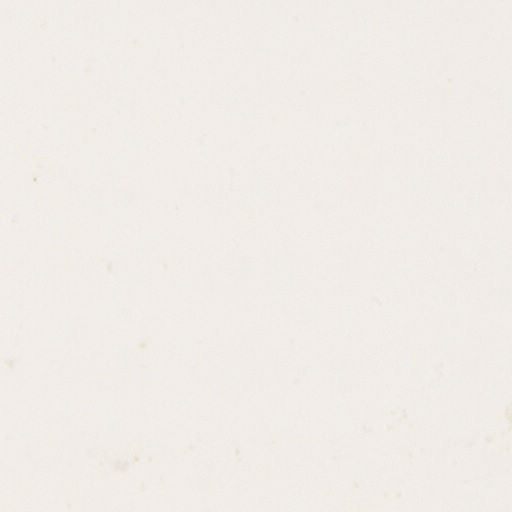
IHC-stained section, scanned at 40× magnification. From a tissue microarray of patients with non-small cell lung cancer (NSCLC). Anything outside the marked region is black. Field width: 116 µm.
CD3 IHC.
Labeled "background".